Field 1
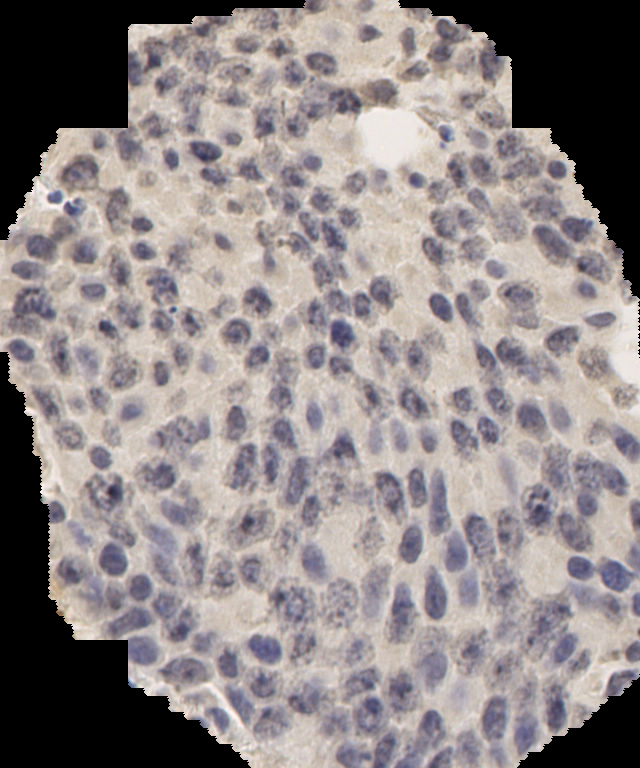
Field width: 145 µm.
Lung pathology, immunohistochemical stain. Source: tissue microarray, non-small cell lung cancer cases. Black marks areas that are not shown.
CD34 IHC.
{"tissue": "tumor"}
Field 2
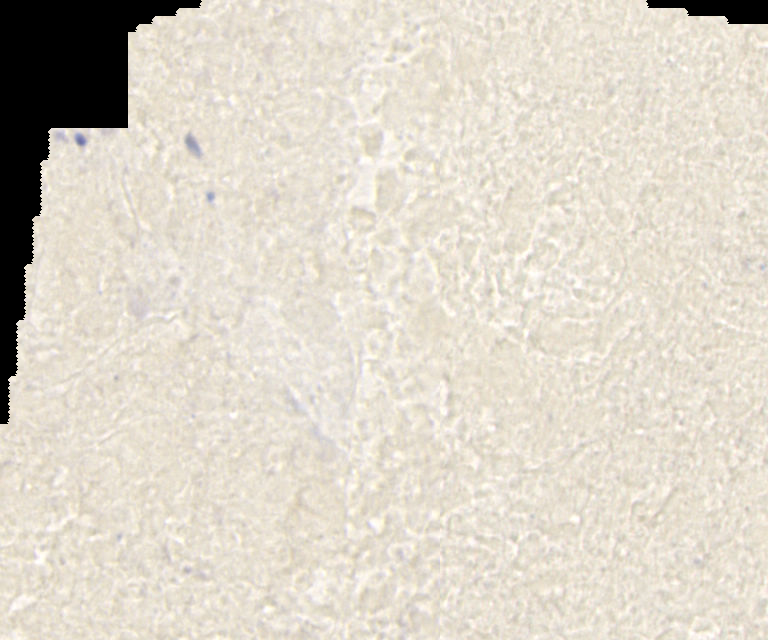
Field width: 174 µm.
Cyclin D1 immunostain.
{"tissue": "necrosis"}
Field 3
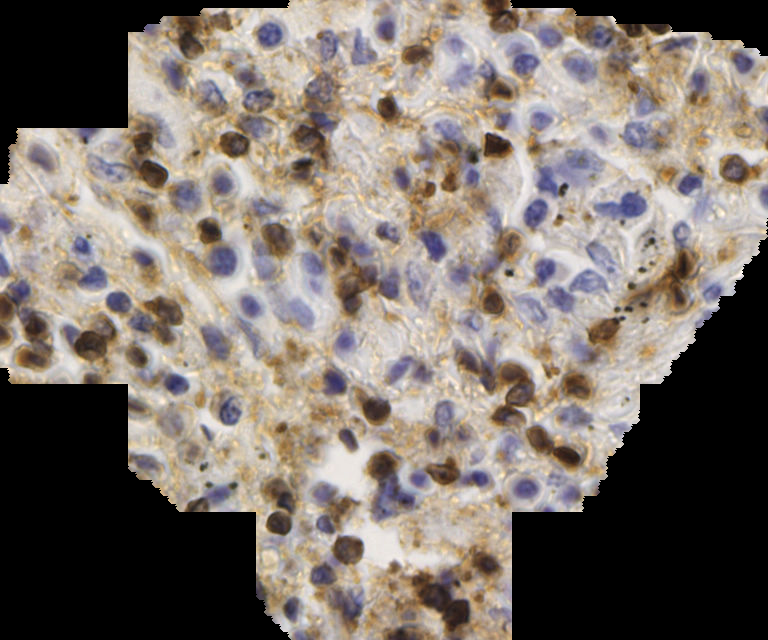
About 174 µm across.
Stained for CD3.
{"tissue": "immune cells"}